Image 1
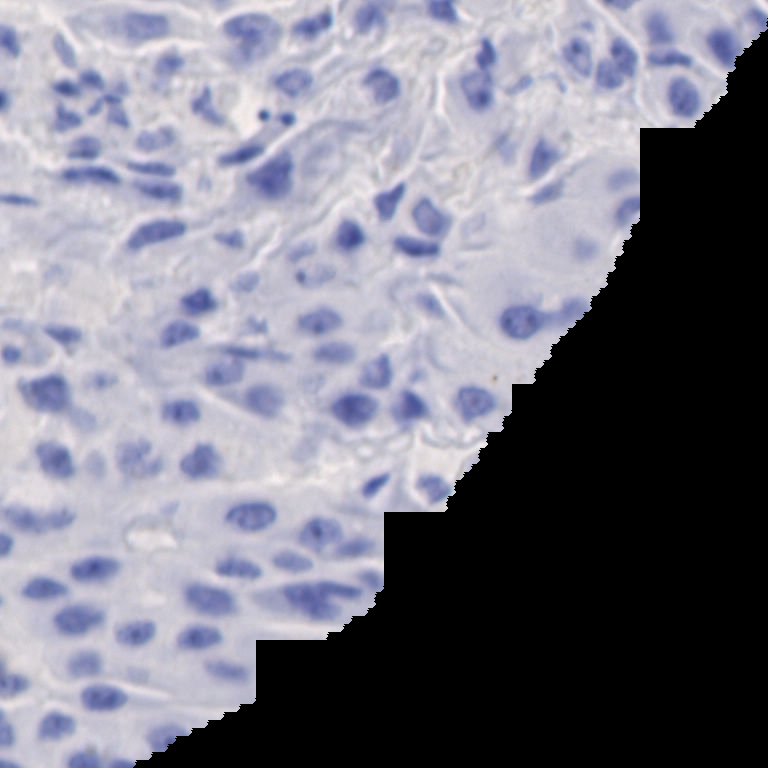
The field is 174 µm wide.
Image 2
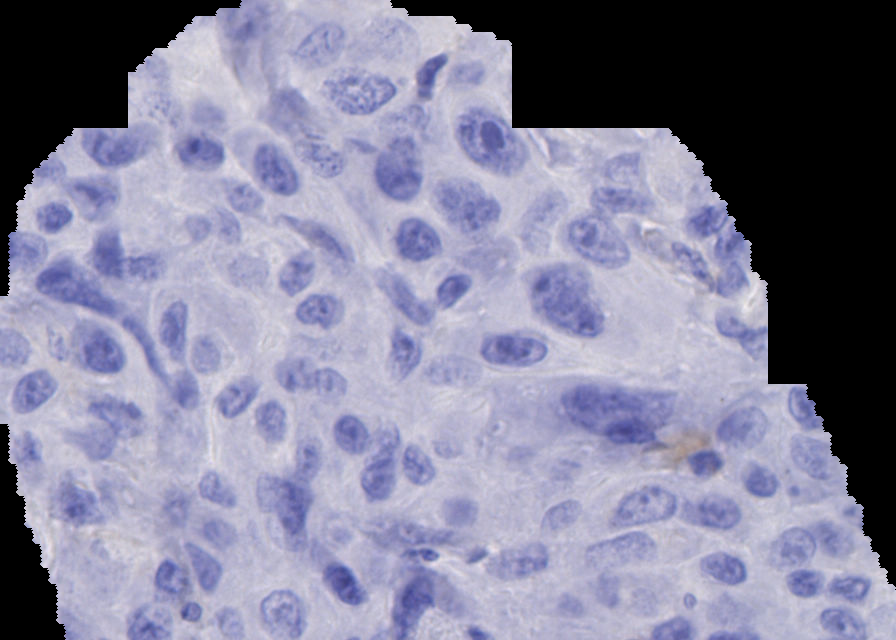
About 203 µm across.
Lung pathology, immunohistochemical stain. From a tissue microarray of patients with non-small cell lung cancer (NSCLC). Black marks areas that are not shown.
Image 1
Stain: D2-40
Tissue: tumor
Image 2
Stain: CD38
Tissue: tumor